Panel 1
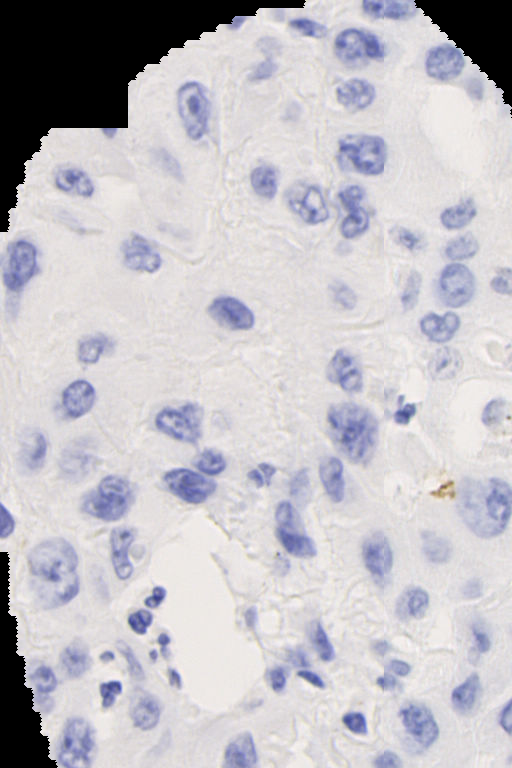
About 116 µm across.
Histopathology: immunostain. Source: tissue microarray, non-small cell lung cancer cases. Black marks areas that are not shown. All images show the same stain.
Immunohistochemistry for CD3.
Tumor.
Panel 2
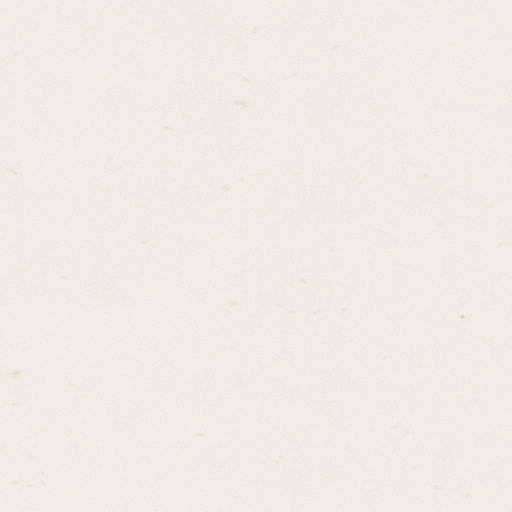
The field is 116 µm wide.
Labeled "background".